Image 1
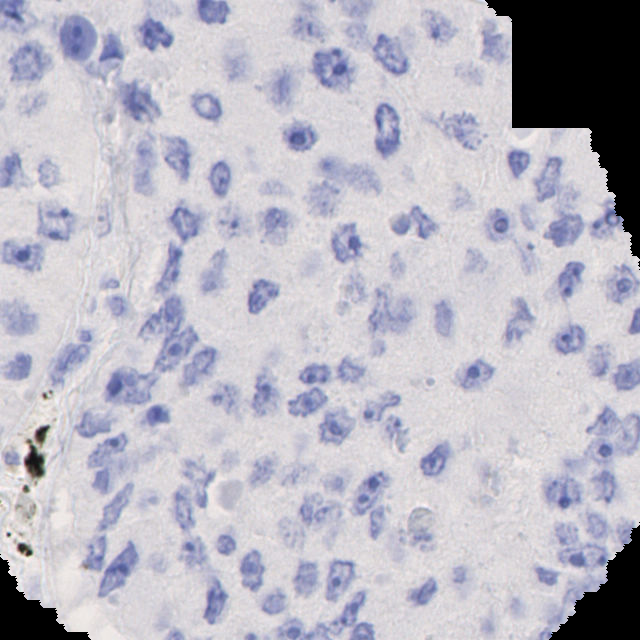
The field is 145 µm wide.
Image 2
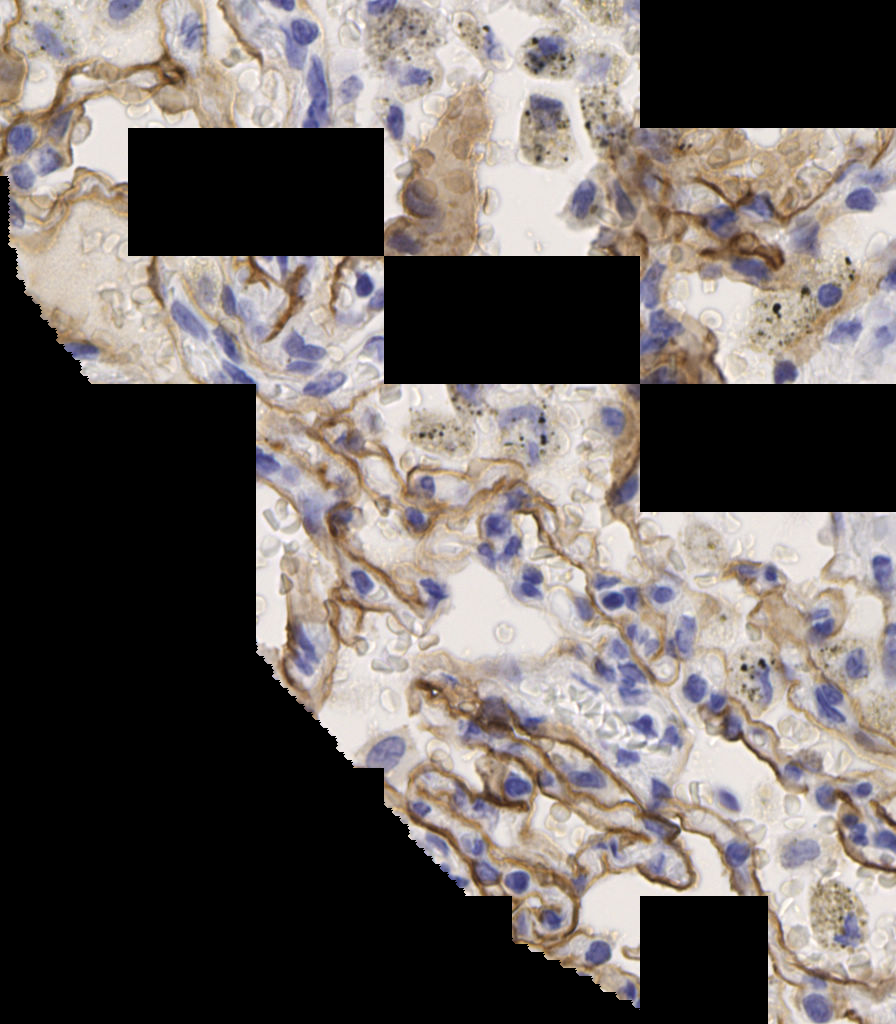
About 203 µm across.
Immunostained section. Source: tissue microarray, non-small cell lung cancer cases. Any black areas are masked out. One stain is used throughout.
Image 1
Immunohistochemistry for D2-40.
Tissue type: tumor tissue.
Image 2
Predominantly alveoli.